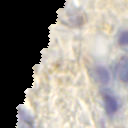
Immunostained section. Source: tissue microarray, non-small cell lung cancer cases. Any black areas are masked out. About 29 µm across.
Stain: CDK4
Tissue: alveoli